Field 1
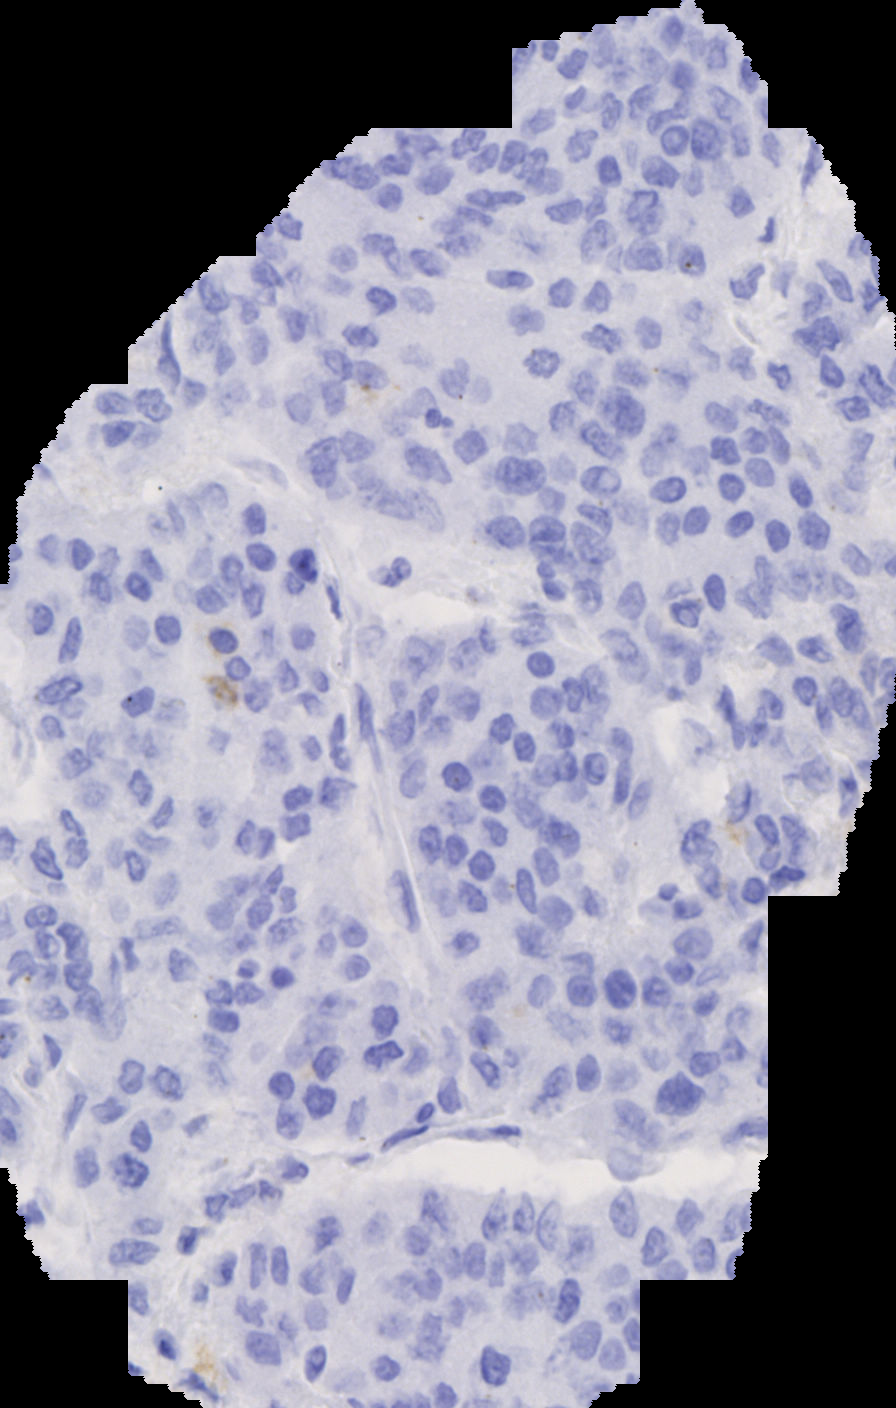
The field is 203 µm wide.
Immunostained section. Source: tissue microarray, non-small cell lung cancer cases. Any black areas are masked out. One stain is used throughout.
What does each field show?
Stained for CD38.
Tumor cells.
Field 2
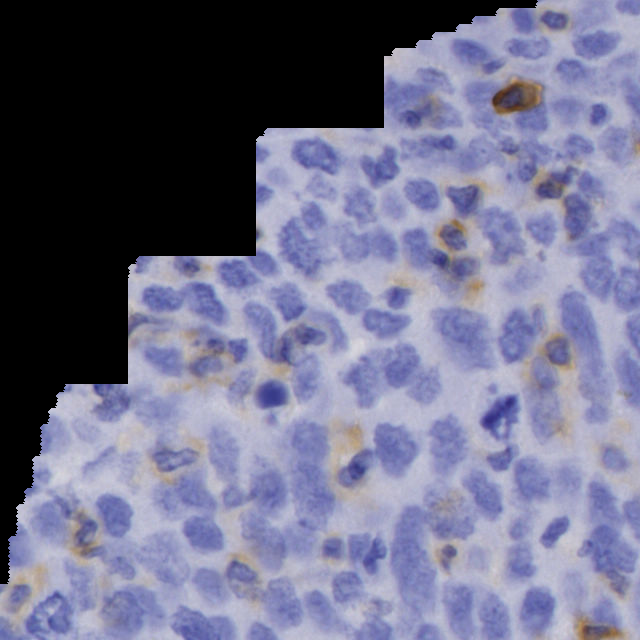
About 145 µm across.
Tumor cells.
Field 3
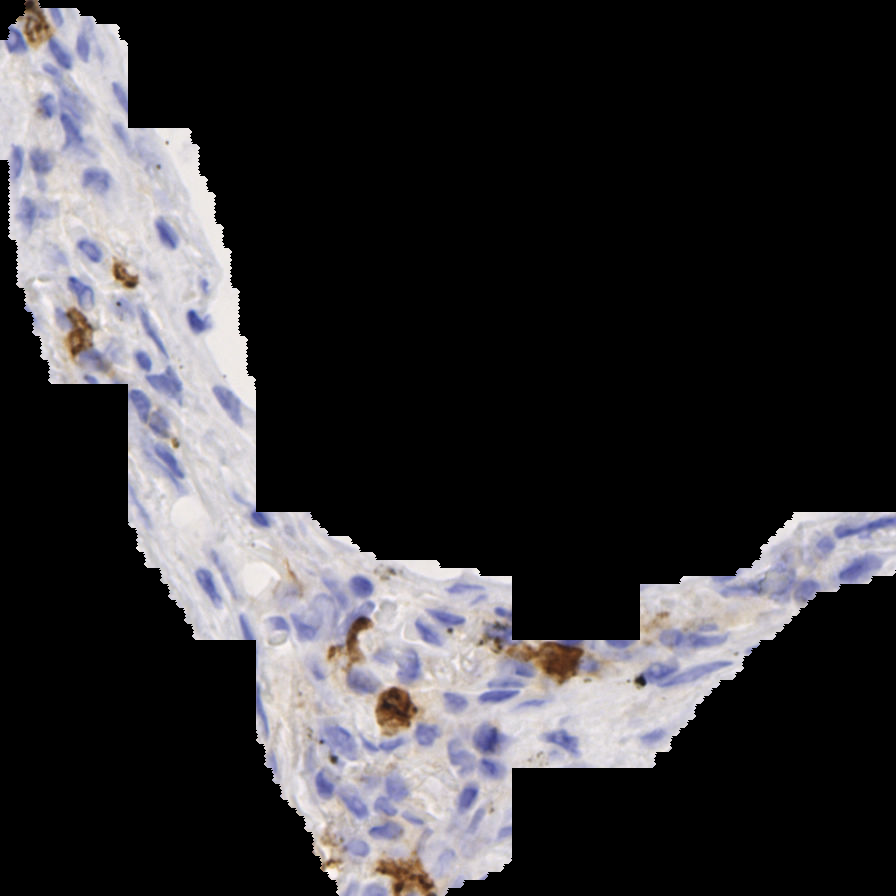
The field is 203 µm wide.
Stromal tissue.